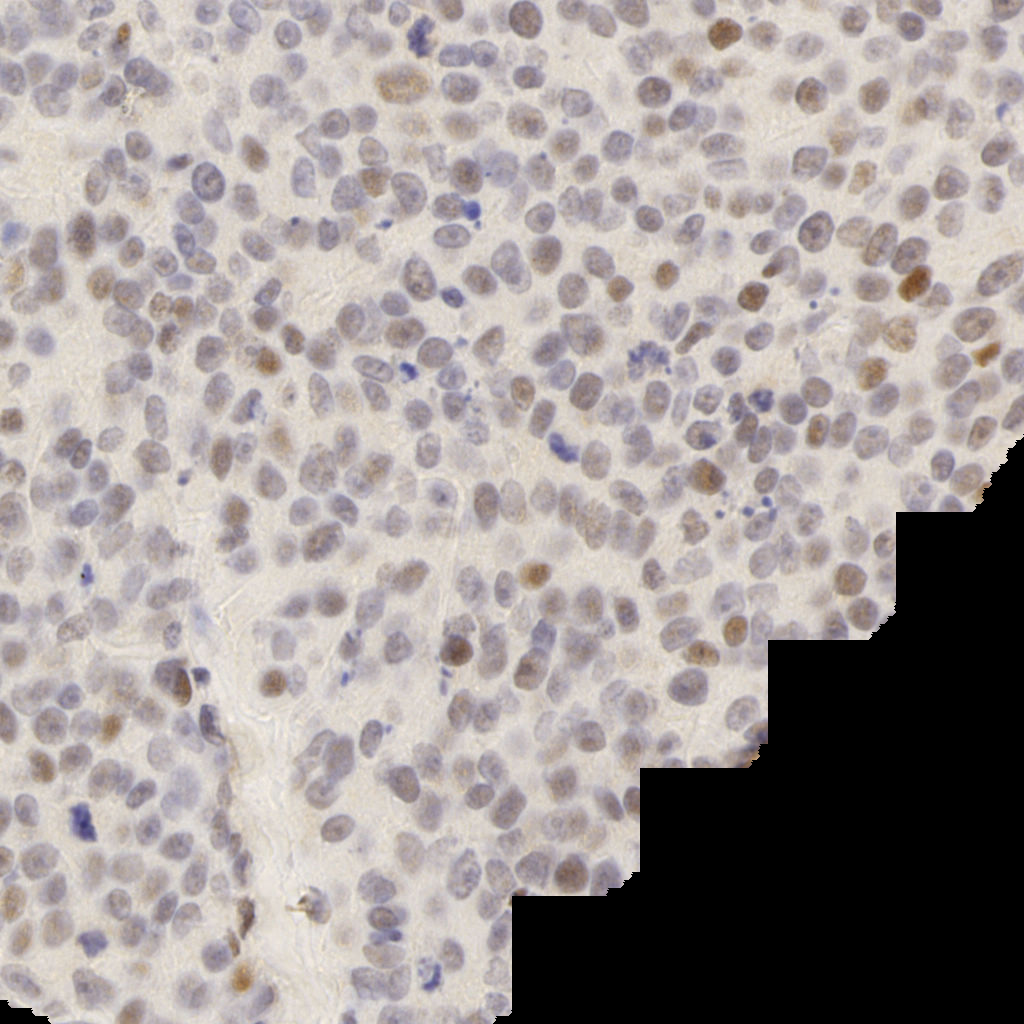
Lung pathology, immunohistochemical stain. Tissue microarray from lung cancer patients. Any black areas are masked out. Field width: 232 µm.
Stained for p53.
This field shows tumor cells.